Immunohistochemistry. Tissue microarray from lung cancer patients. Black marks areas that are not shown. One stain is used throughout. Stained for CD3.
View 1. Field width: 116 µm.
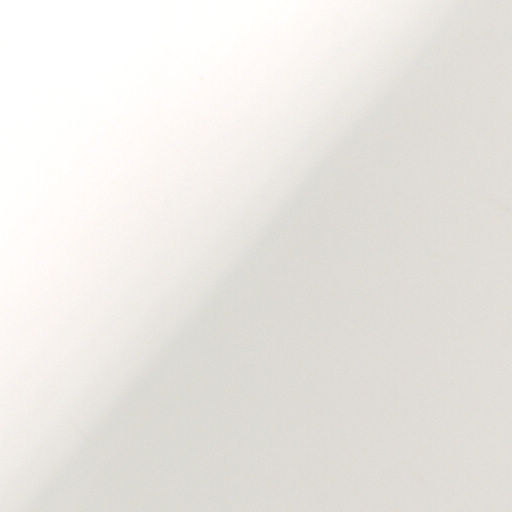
Tissue type: background.
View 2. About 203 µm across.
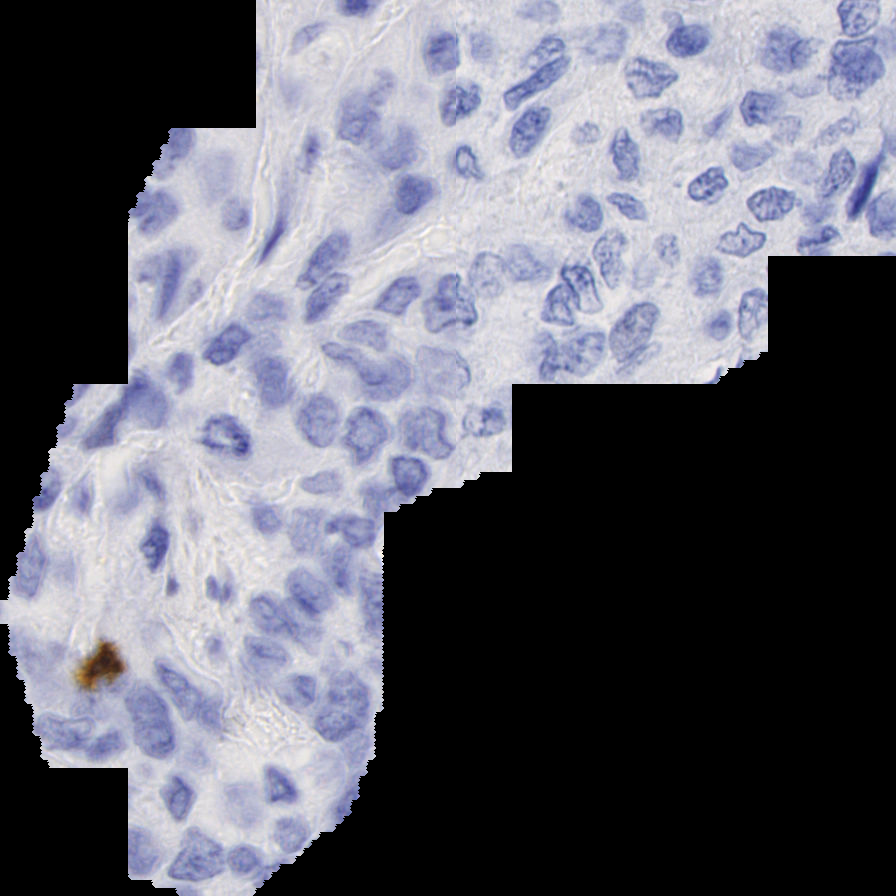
The field consists mainly of tumor tissue.